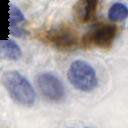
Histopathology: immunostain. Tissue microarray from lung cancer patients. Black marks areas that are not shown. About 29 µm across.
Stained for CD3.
The region was marked as alveolar tissue.